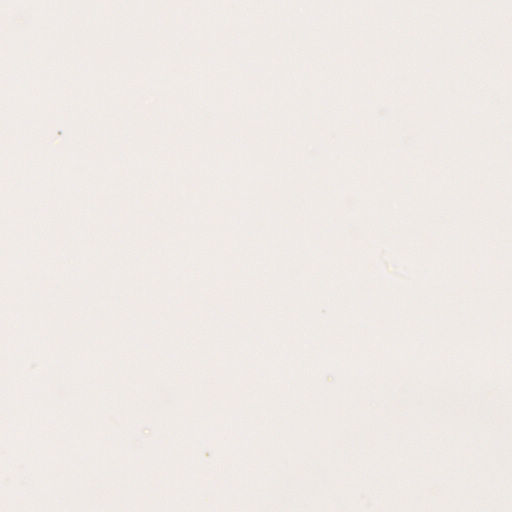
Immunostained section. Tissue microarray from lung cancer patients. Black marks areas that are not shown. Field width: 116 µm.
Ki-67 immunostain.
{"tissue": "background"}